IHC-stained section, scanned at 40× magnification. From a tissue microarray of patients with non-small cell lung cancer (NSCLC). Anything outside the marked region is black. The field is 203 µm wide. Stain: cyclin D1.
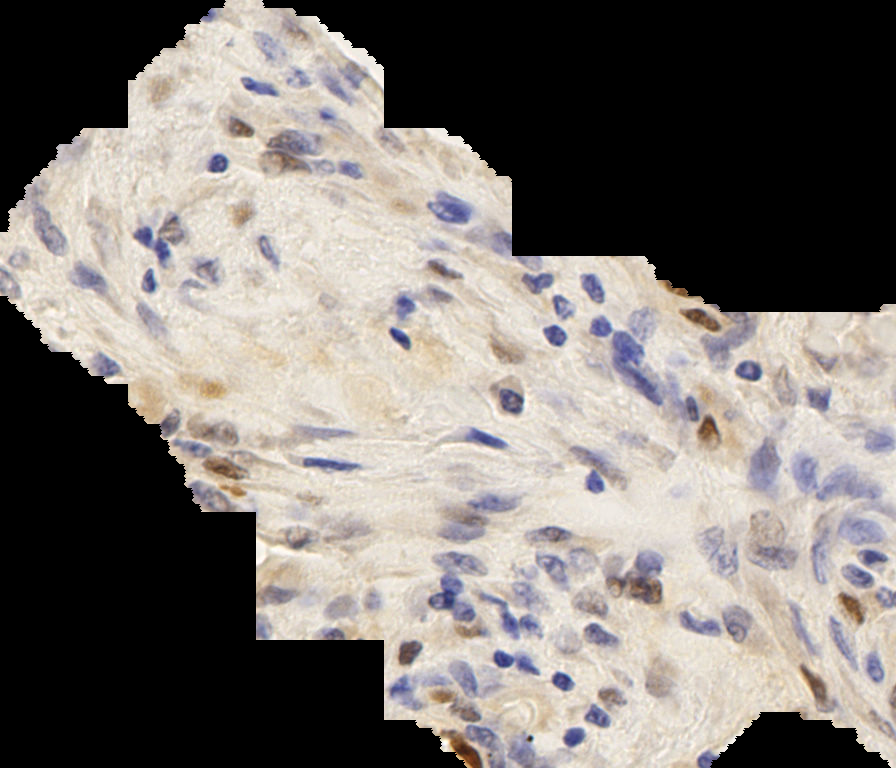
Stroma.